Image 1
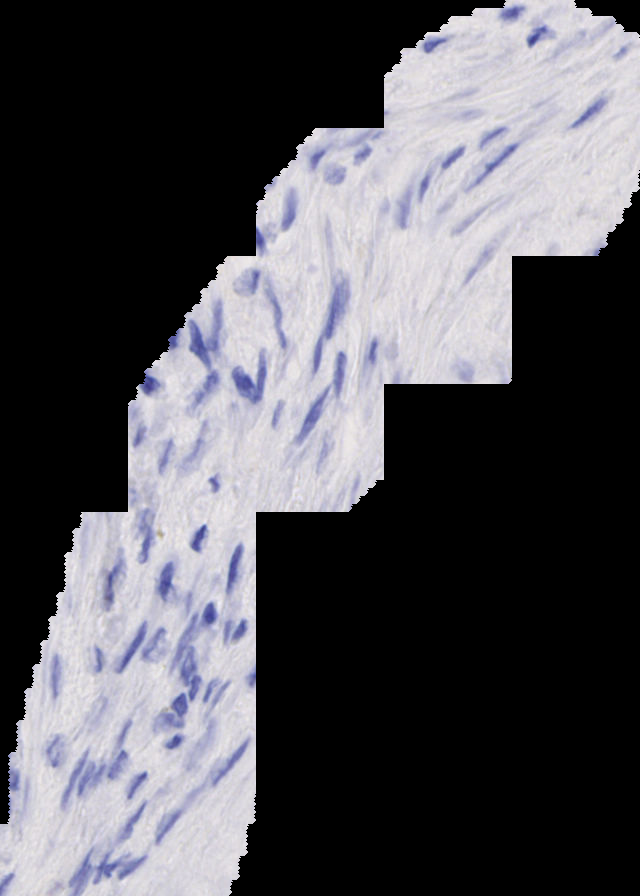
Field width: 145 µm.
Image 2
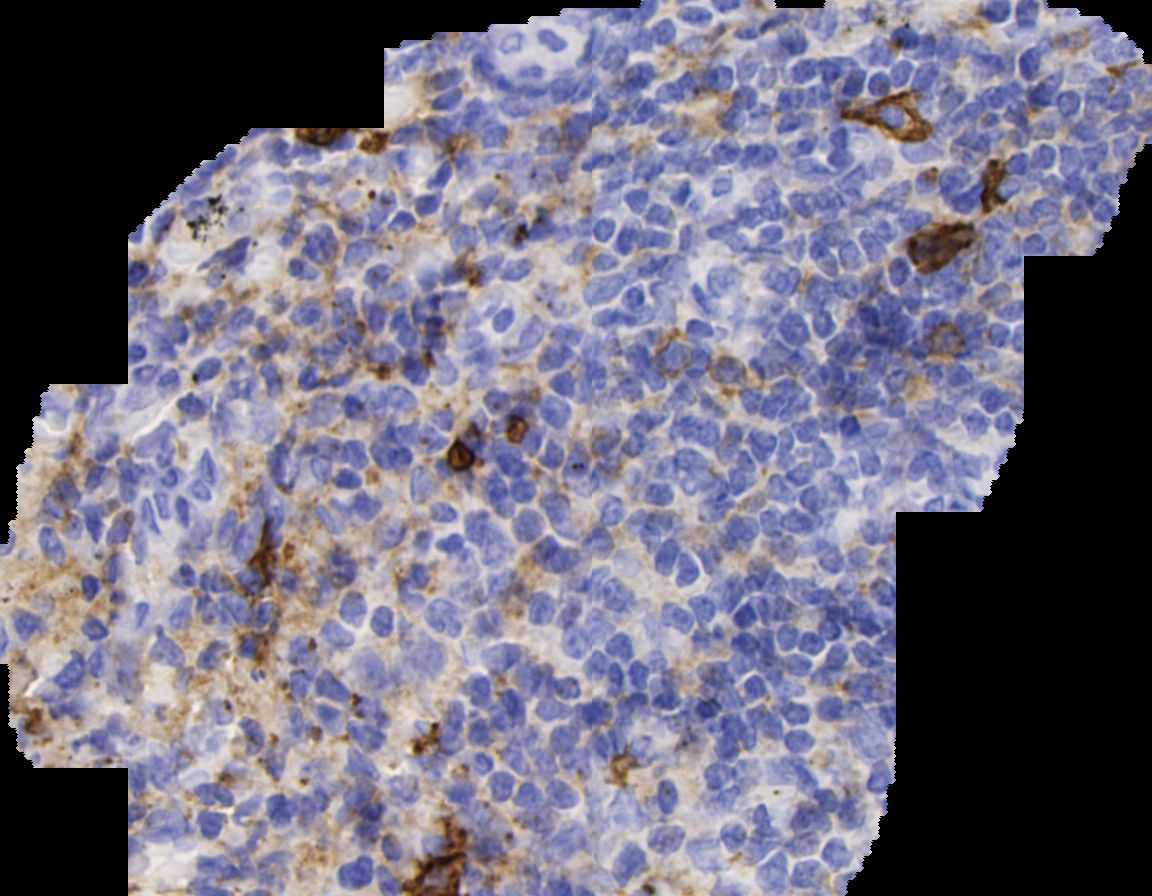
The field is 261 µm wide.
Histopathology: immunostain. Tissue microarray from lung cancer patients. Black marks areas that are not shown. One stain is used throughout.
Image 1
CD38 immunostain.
The field consists mainly of stroma.
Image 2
The field consists mainly of immune cells.